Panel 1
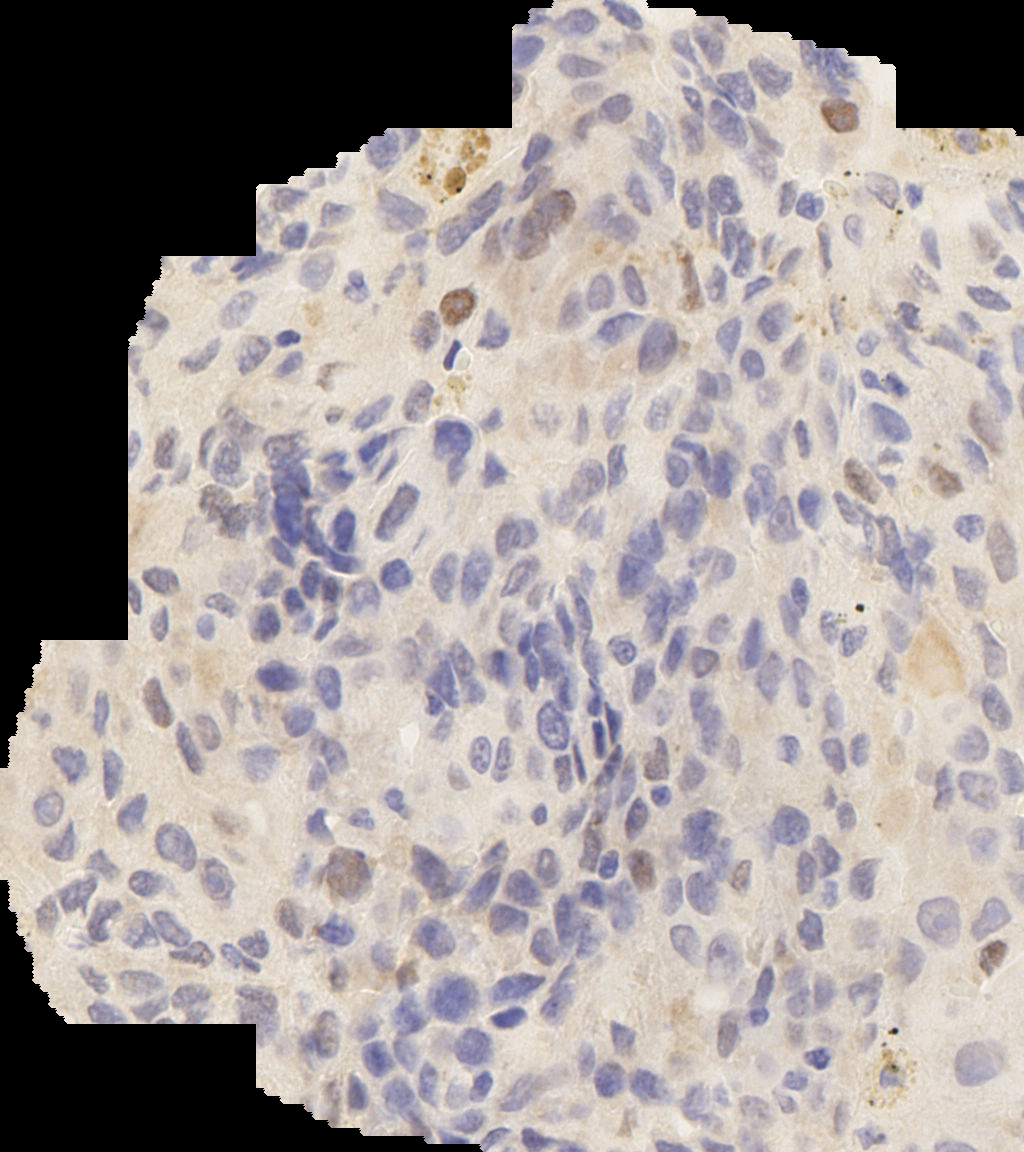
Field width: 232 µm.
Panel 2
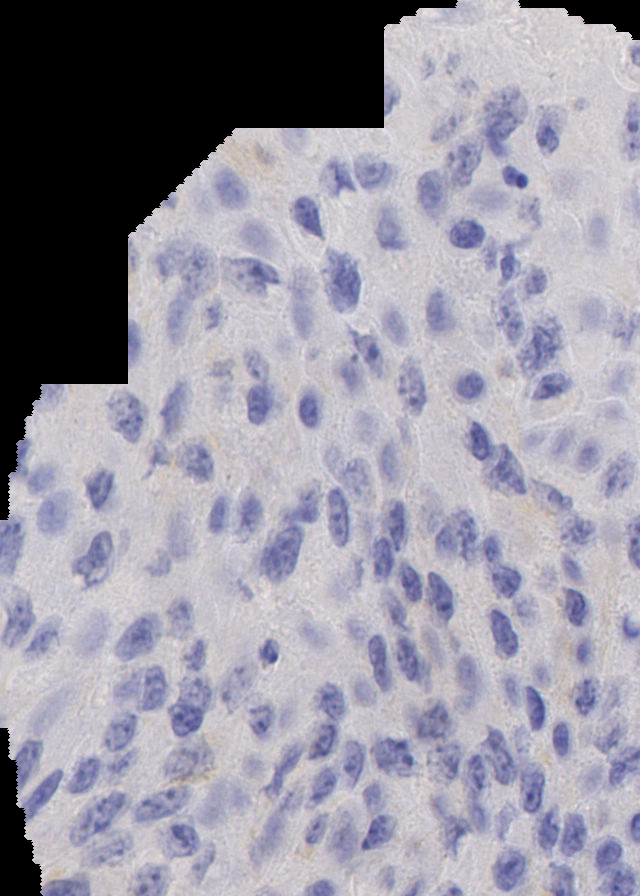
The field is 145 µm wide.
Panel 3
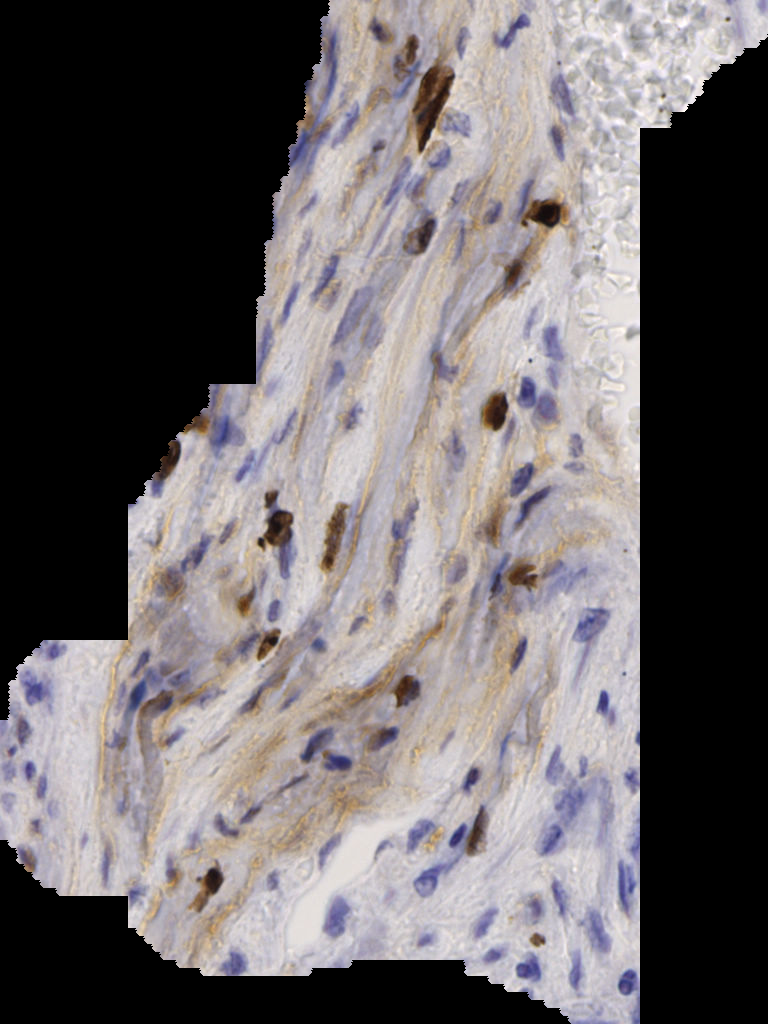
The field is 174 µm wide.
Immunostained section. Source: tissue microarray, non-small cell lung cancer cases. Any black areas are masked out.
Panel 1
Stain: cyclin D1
Tissue: tumor
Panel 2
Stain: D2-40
Tissue: tumor
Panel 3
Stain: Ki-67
Tissue: stroma